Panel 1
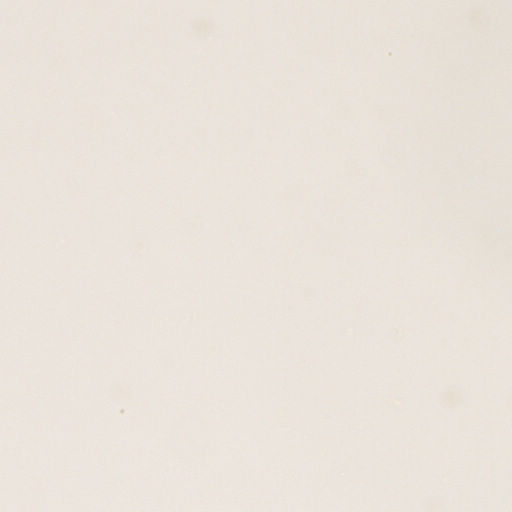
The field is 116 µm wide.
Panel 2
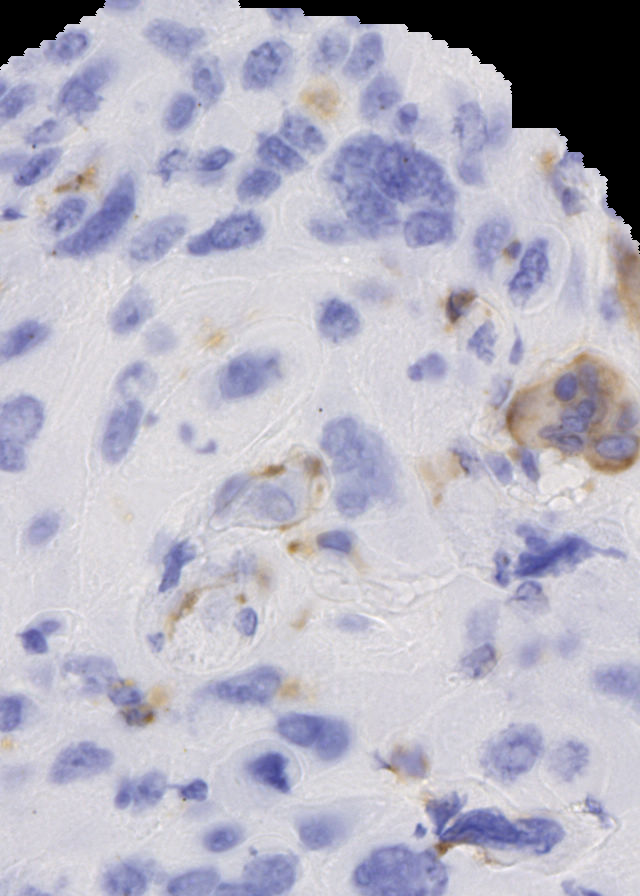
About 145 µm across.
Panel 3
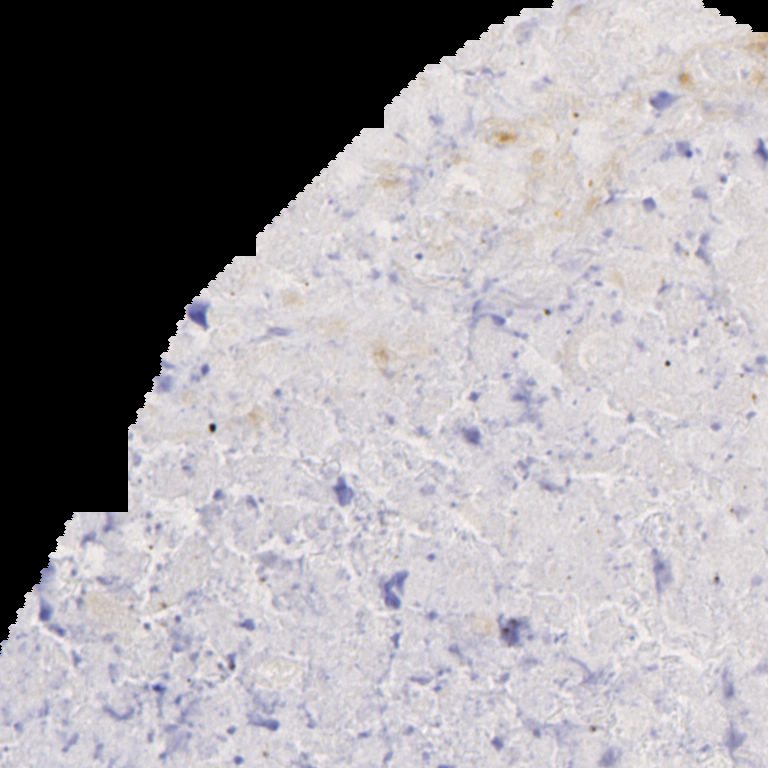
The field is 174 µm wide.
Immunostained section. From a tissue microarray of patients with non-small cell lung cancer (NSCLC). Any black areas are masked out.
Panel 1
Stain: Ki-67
Tissue: background
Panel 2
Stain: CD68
Tissue: tumor
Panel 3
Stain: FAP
Tissue: necrosis